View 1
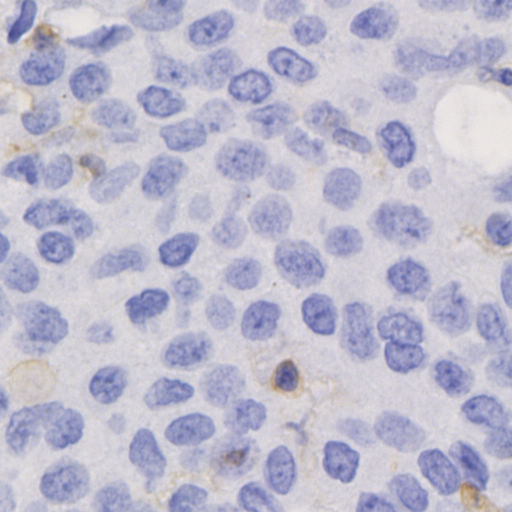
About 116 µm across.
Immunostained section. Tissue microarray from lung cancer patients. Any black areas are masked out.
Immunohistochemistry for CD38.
Predominantly tumor cells.
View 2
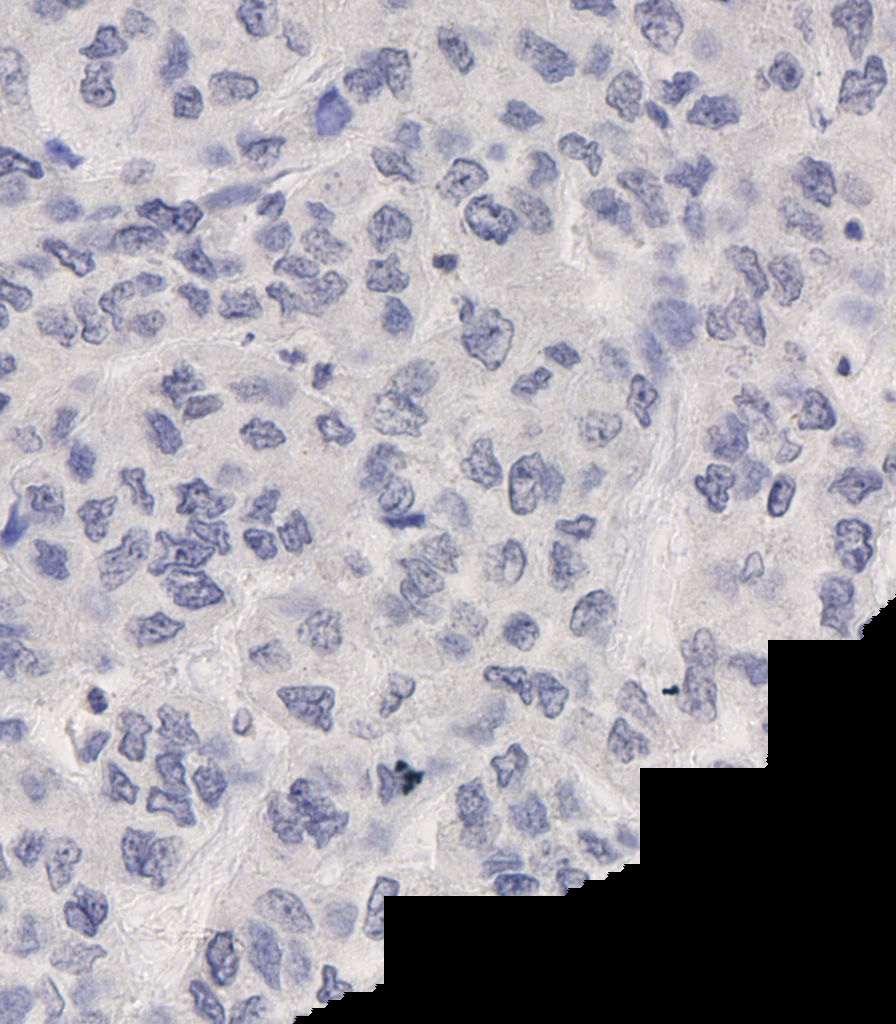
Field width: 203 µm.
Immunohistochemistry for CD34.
This field shows tumor cells.